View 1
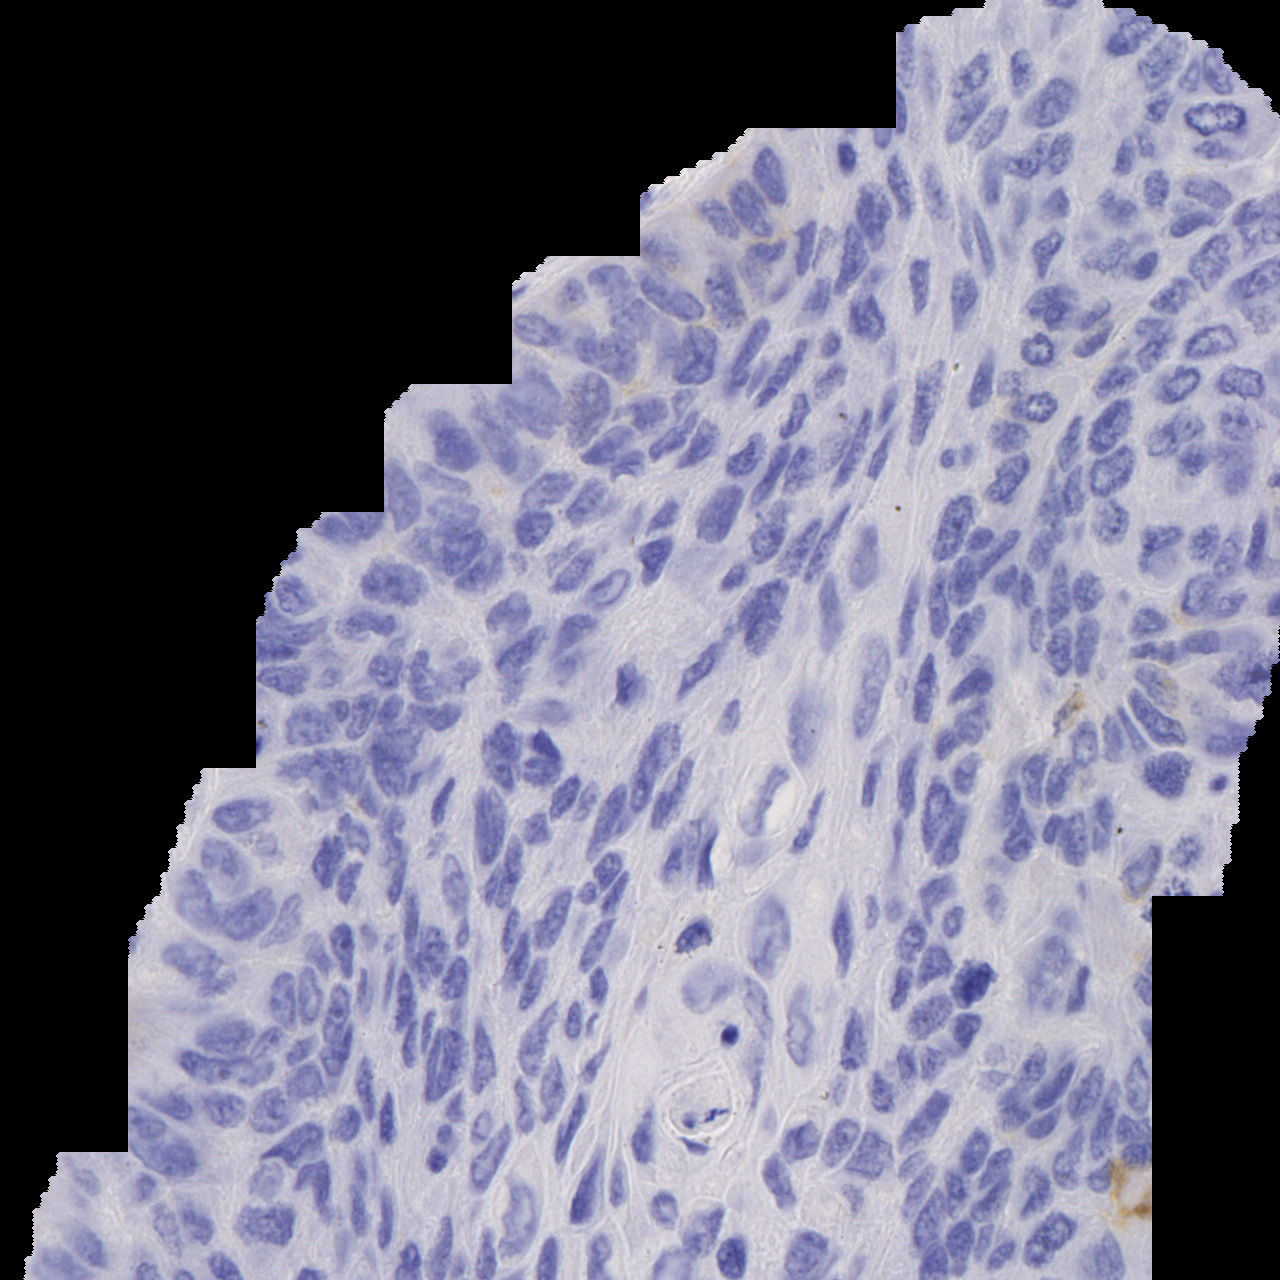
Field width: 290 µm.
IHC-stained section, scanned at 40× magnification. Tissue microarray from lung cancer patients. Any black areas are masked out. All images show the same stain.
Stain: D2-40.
{"tissue": "tumor"}
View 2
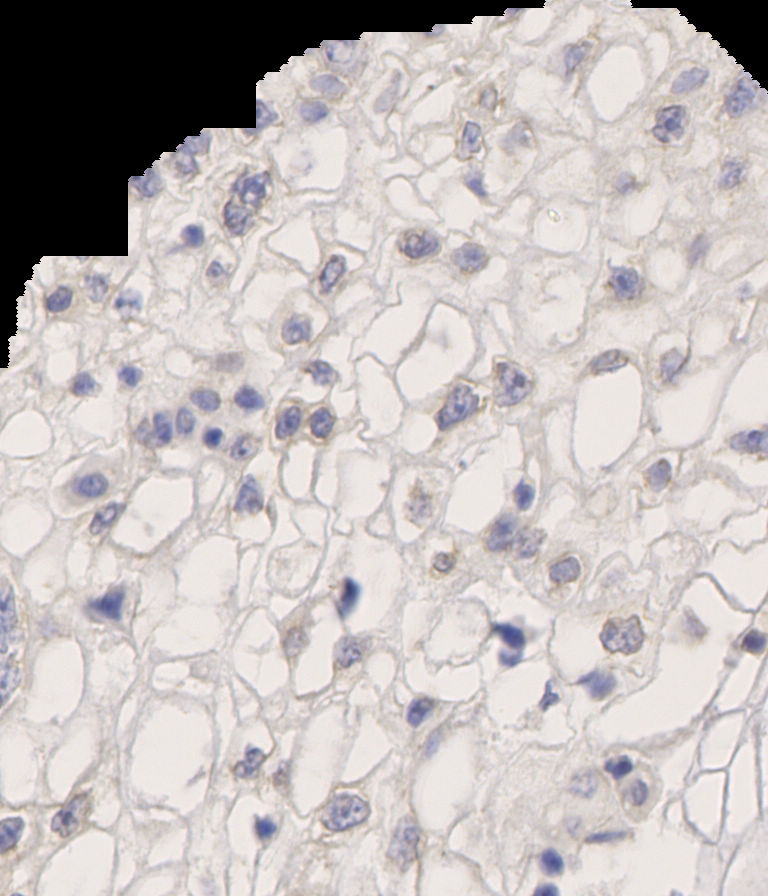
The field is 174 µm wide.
{"tissue": "tumor"}